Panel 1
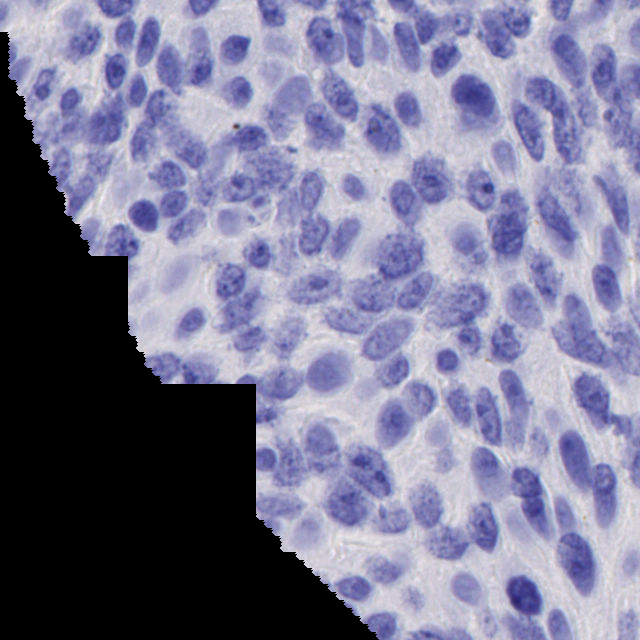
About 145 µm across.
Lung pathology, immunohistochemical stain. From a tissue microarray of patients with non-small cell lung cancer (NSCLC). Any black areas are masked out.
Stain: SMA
Tissue: tumor
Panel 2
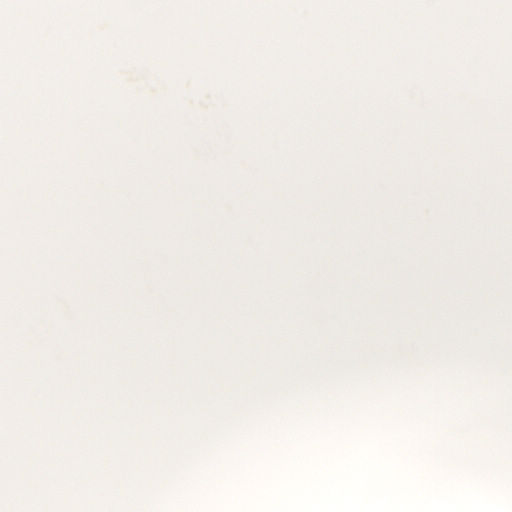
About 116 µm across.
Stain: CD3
Tissue: background